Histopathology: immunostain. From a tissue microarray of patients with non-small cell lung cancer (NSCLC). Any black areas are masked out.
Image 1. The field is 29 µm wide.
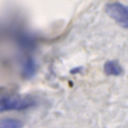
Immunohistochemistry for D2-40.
This field shows alveolar tissue.
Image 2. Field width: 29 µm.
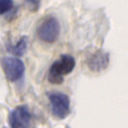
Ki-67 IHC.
Alveolar tissue.
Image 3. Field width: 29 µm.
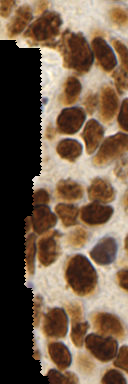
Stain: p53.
This field shows tumor tissue.